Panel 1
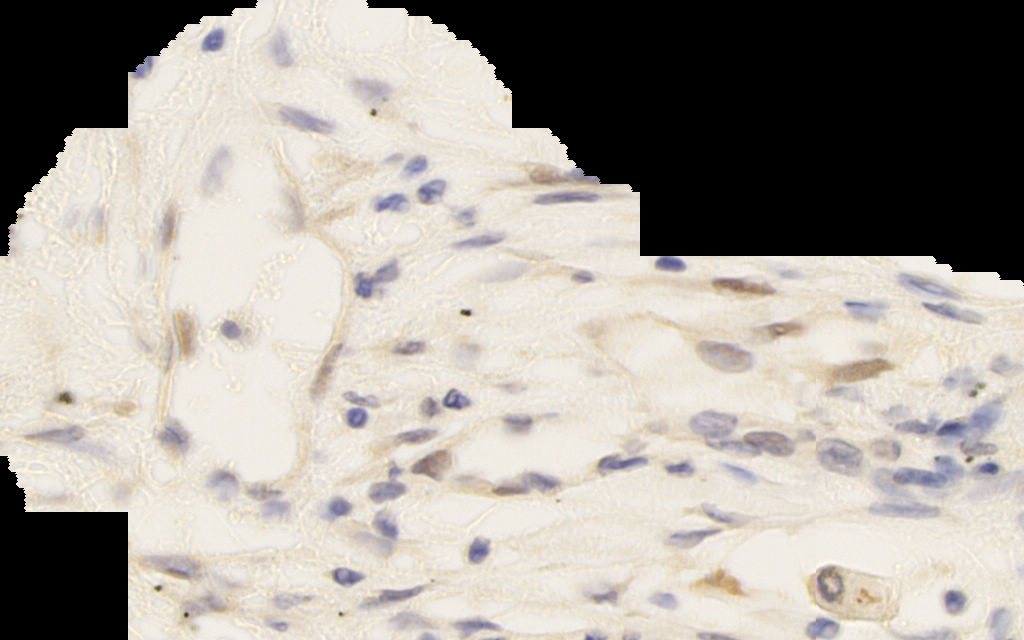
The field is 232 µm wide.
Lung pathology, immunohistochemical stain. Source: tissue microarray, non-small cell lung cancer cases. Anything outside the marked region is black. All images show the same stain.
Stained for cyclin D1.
Predominantly stroma.
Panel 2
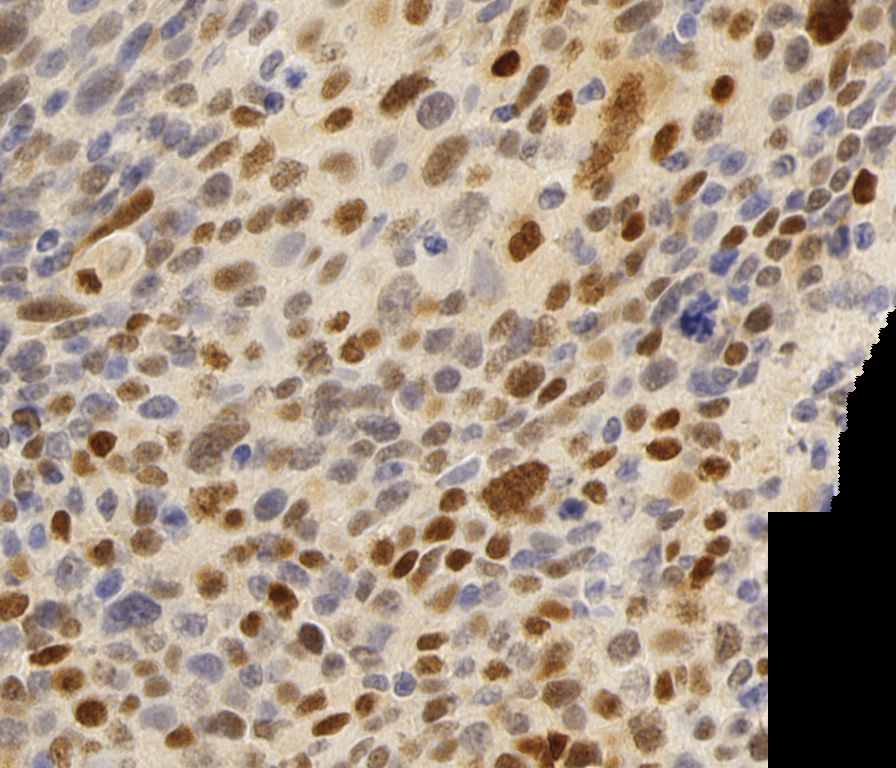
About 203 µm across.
The field consists mainly of tumor cells.